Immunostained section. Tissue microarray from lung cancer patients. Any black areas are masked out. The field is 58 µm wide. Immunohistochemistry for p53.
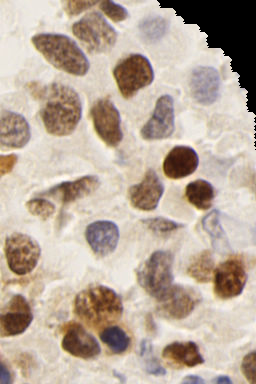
The field consists mainly of tumor cells.